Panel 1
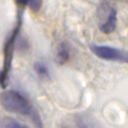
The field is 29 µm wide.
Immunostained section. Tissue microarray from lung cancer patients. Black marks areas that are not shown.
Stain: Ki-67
Tissue: alveoli
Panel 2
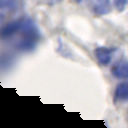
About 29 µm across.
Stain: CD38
Tissue: alveoli
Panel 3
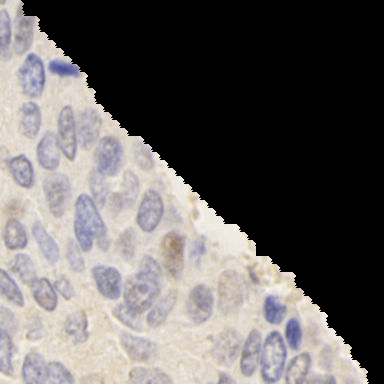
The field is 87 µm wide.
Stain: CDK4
Tissue: tumor